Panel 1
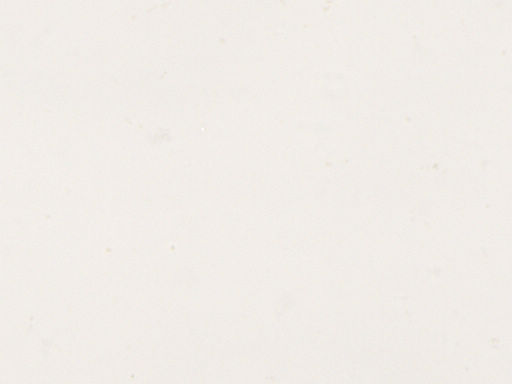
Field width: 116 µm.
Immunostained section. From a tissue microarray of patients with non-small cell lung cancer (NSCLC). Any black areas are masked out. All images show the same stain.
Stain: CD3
Tissue: background
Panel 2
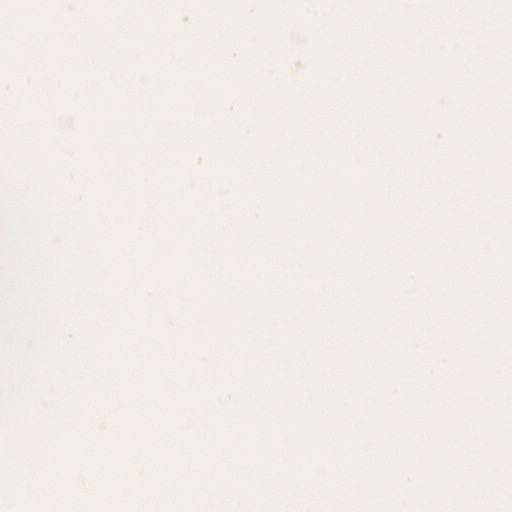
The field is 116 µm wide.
Tissue: background